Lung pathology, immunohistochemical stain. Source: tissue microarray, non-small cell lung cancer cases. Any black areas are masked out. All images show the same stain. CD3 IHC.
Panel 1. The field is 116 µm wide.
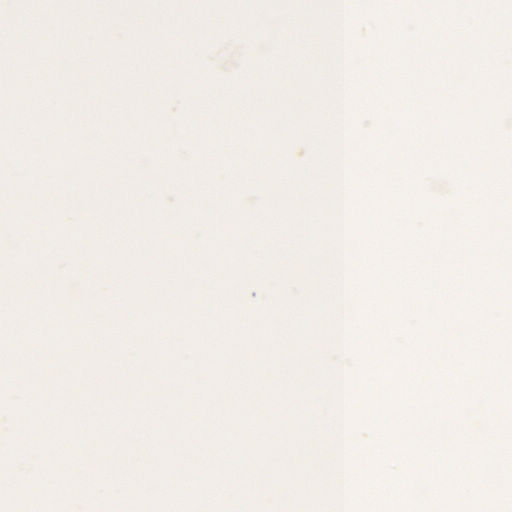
Tissue type: background.
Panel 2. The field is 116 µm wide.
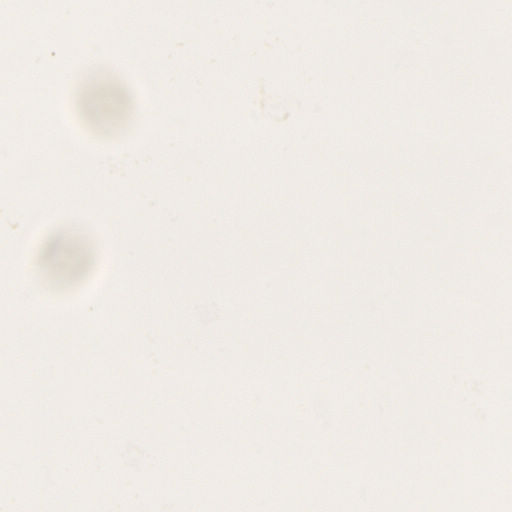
Background.
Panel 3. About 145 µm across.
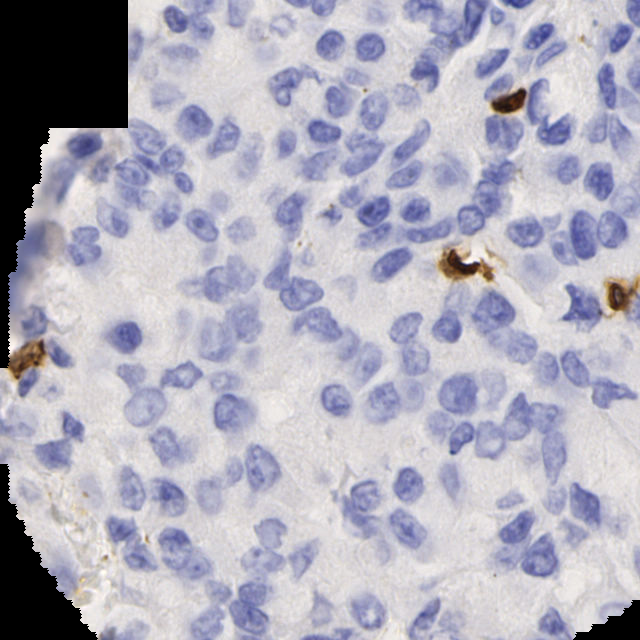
The region was marked as tumor cells.